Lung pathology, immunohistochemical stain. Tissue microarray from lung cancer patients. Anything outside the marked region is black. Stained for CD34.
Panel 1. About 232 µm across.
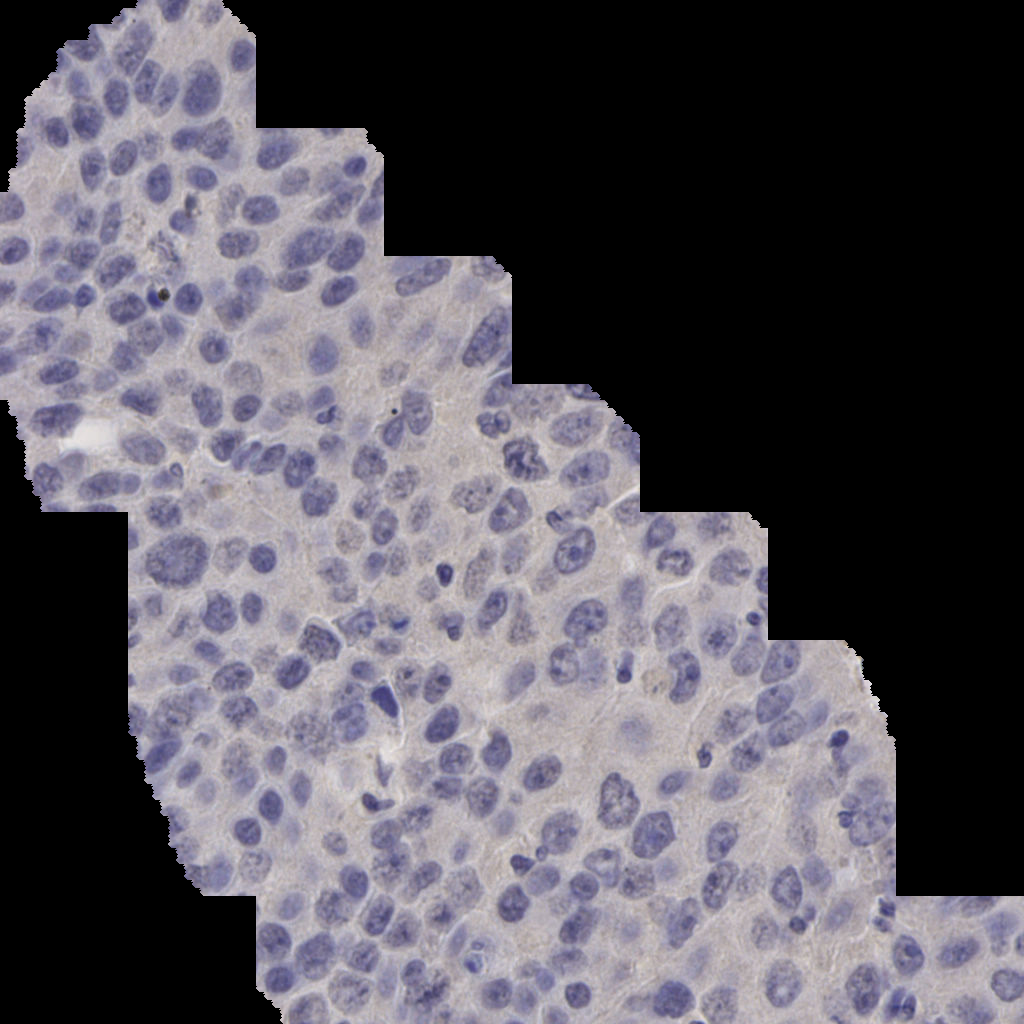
Predominantly tumor tissue.
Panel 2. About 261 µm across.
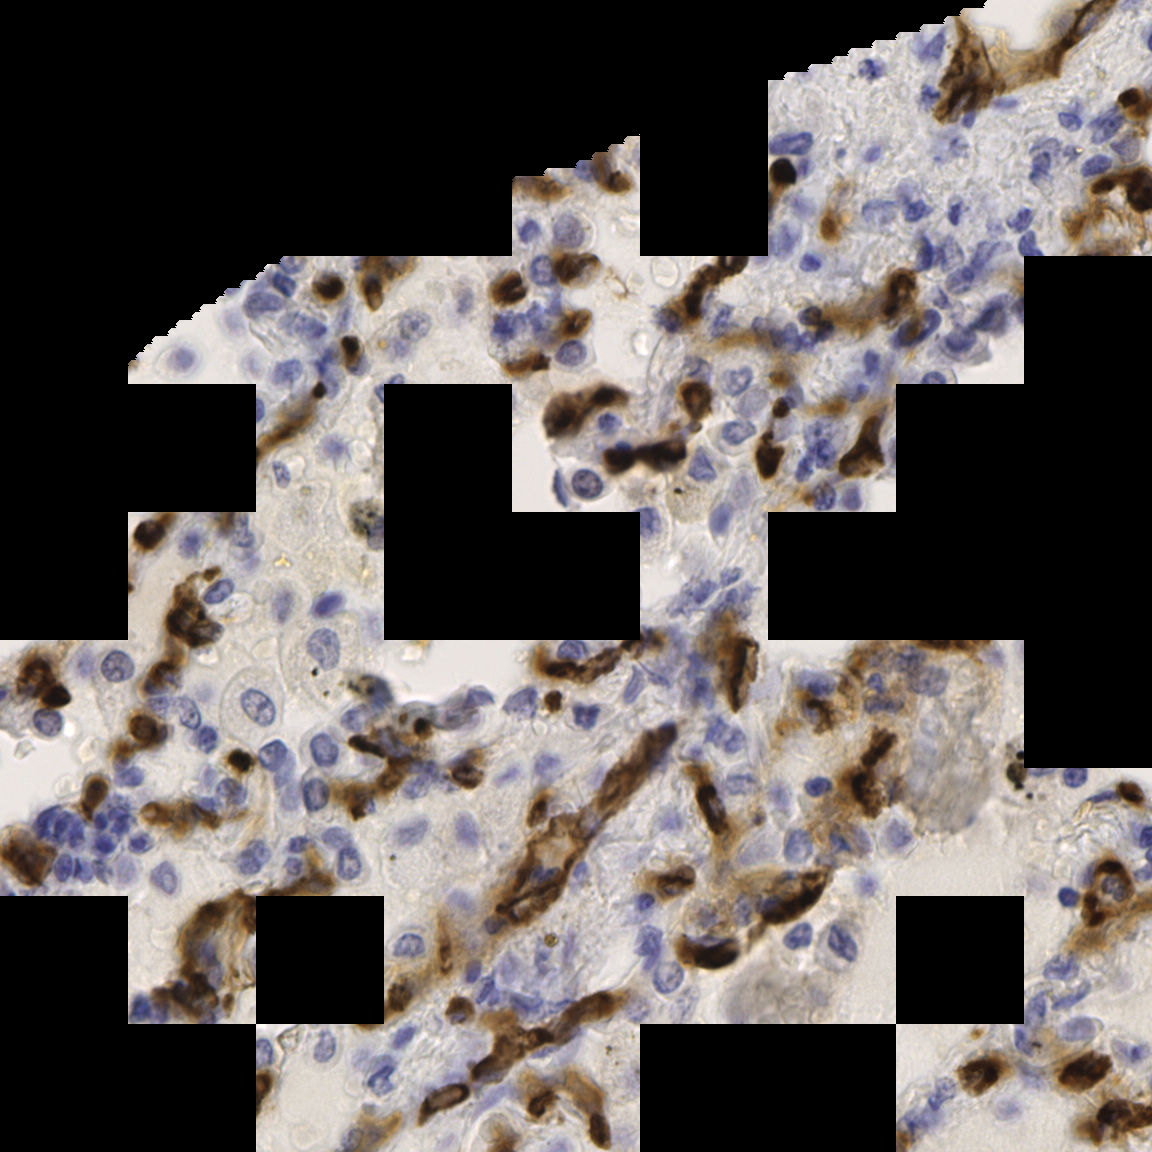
Predominantly alveolar tissue.